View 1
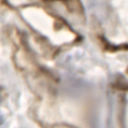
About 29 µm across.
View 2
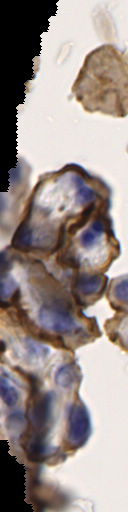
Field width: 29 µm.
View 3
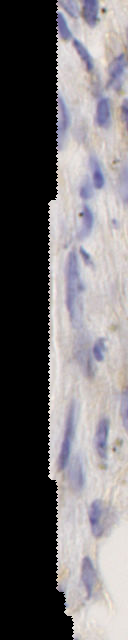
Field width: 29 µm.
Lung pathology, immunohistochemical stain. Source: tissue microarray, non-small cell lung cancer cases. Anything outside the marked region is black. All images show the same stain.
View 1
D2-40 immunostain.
Predominantly alveolar tissue.
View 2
This field shows alveolar tissue.
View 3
This field shows stromal tissue.